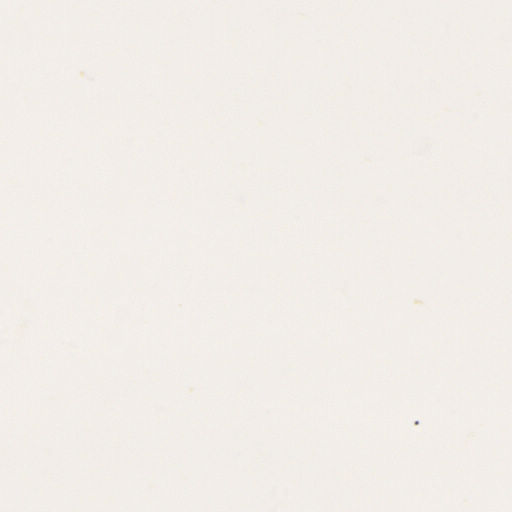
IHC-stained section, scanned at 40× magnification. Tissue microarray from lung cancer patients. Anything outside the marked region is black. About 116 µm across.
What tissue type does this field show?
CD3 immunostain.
Background.